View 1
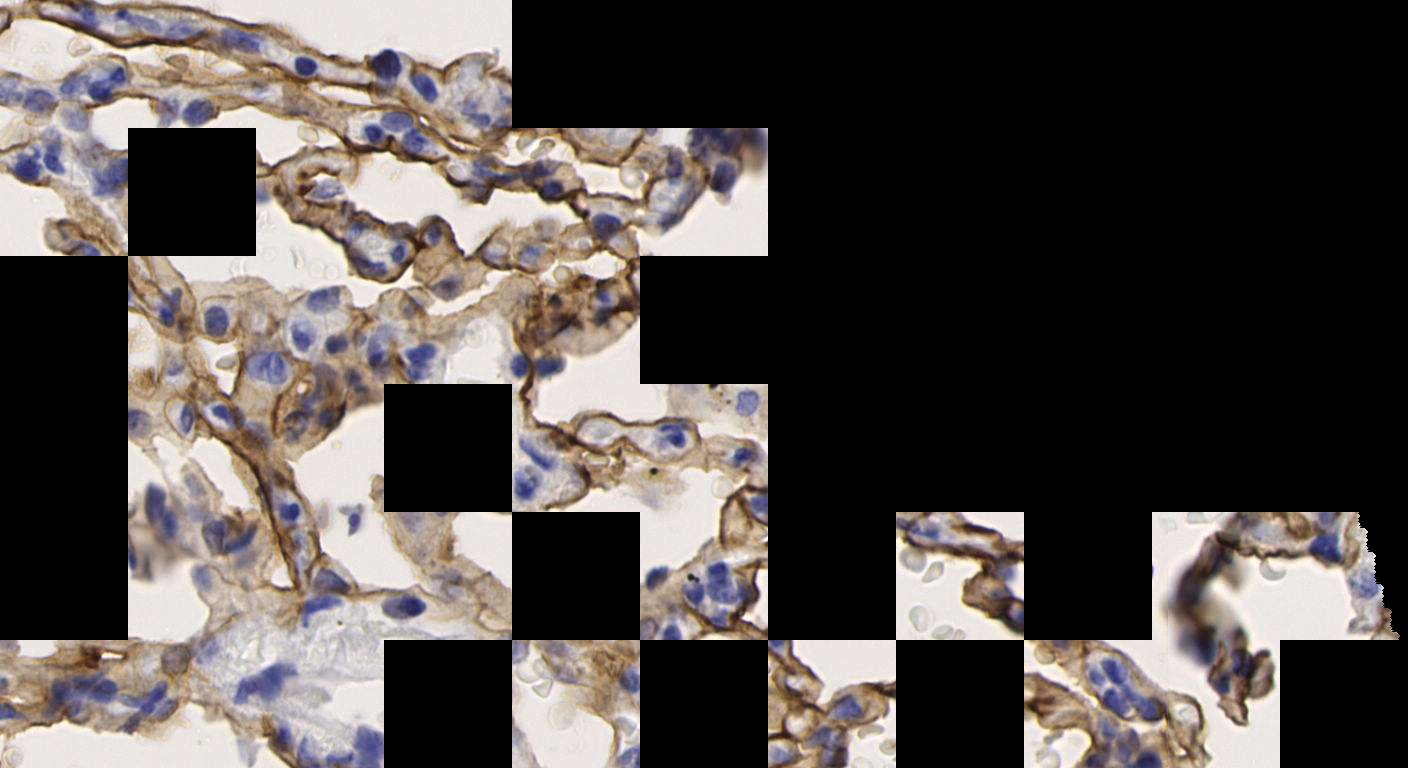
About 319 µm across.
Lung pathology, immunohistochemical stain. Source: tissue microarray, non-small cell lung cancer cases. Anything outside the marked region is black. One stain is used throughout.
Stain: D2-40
Tissue: alveoli
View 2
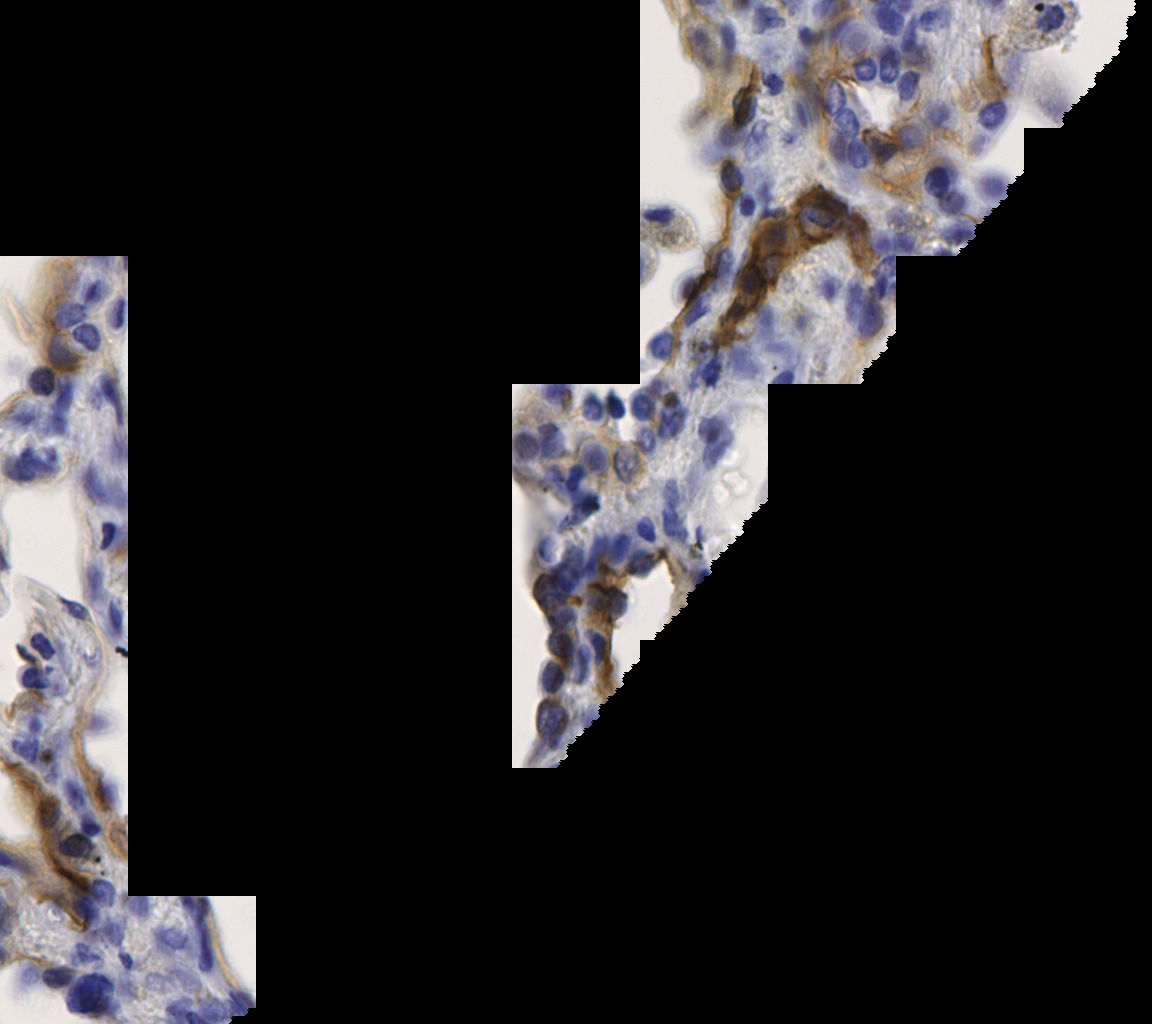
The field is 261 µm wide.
Tissue: alveoli